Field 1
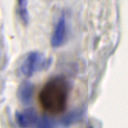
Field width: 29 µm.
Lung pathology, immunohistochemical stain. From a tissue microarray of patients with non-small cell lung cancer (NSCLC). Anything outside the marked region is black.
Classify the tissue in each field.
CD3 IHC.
Alveoli.
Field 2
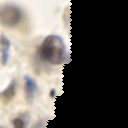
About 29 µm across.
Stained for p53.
Alveoli.